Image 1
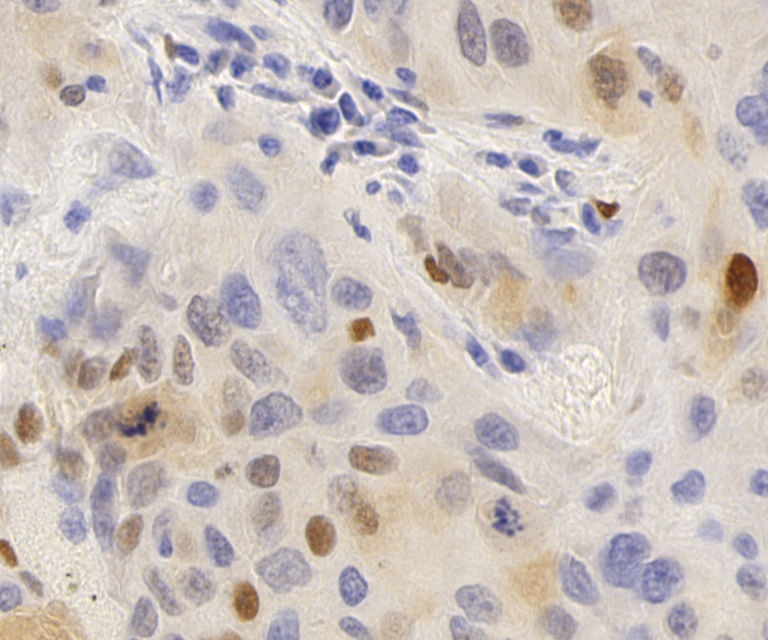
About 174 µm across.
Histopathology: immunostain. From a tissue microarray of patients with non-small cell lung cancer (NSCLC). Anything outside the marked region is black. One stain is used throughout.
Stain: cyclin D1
Tissue: tumor
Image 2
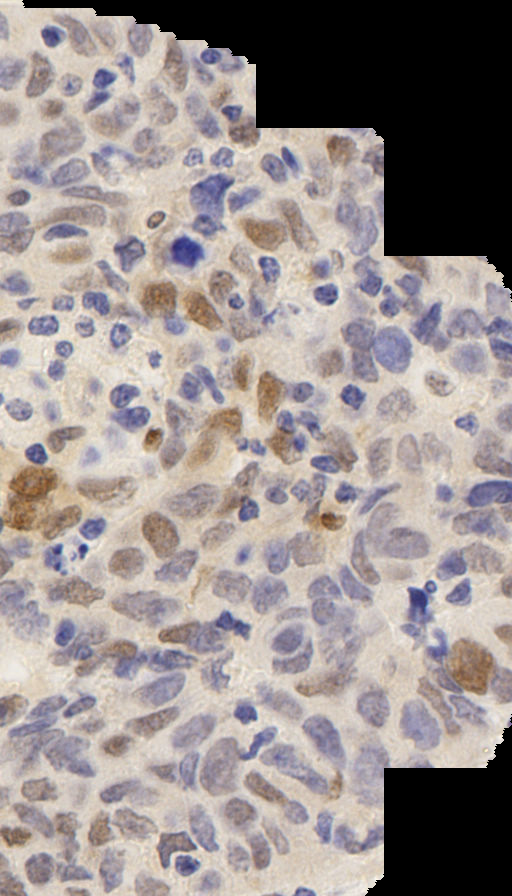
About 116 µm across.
Tissue: tumor
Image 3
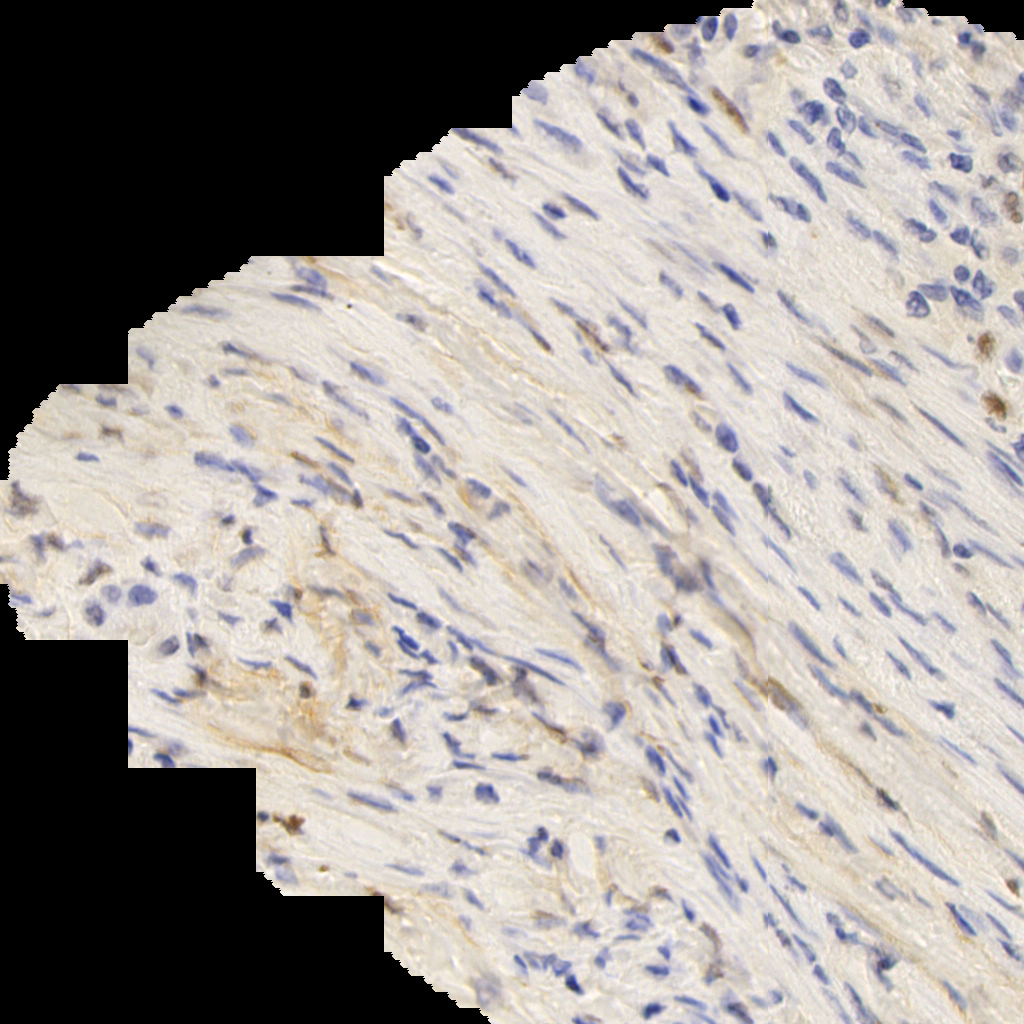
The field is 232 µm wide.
Tissue: stroma